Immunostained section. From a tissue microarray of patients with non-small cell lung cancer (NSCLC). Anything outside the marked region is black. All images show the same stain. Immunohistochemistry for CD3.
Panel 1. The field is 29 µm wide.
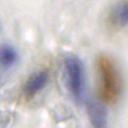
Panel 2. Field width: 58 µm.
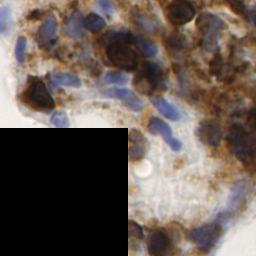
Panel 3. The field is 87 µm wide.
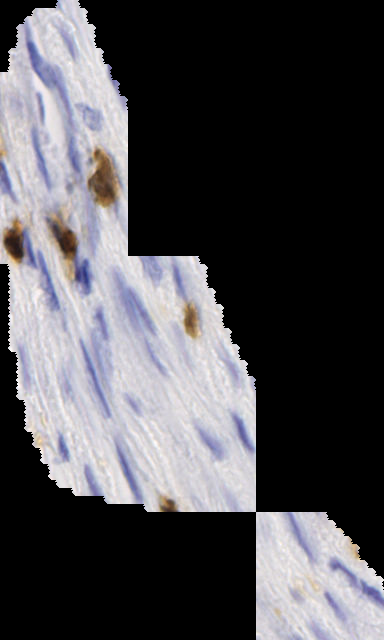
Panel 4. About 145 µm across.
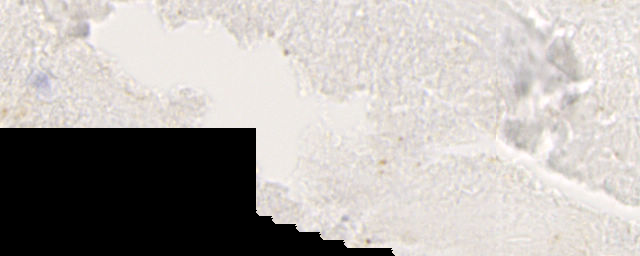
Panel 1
Tissue: alveoli
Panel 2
Tissue: alveoli
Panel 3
Tissue: stroma
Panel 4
Tissue: necrosis